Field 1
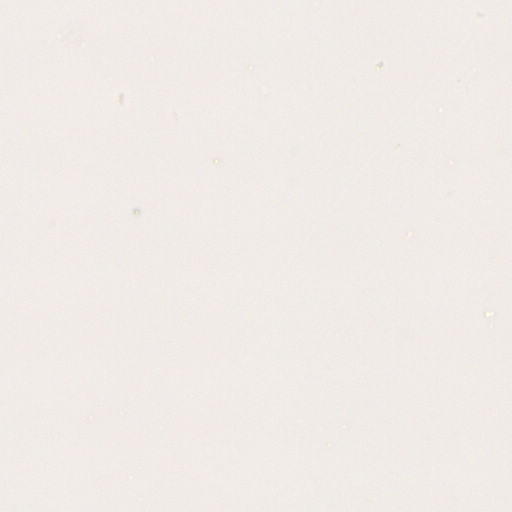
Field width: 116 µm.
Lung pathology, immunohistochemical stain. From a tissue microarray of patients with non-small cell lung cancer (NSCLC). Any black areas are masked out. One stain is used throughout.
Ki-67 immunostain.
Labeled "background".
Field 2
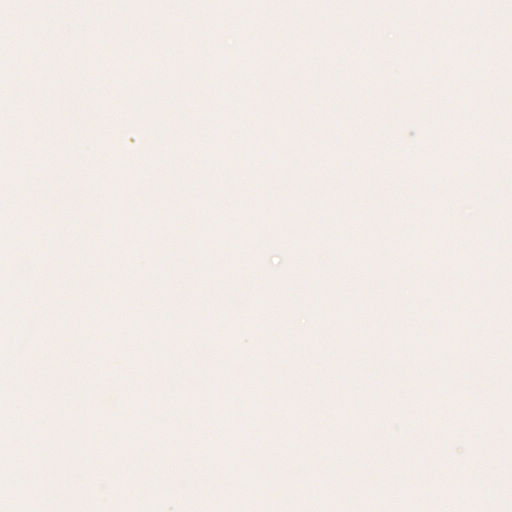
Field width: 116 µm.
Background.